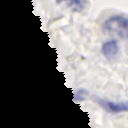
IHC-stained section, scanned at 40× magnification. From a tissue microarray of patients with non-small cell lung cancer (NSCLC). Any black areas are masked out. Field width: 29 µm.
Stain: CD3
Tissue: alveoli